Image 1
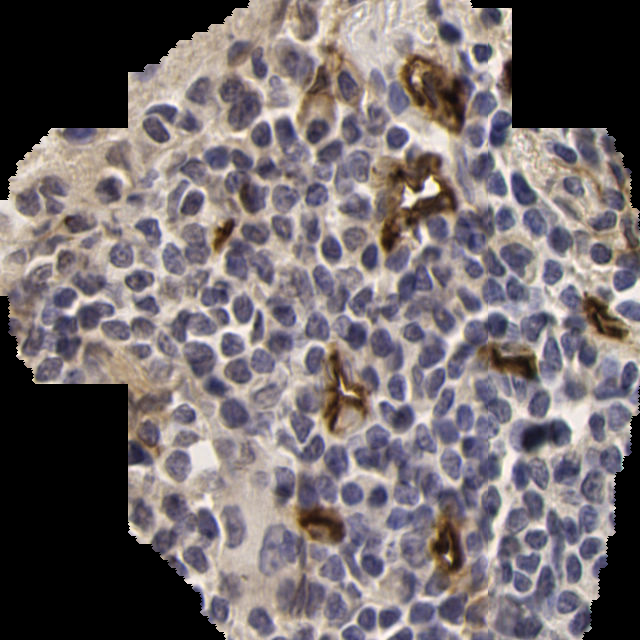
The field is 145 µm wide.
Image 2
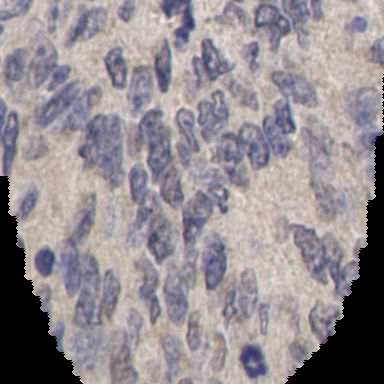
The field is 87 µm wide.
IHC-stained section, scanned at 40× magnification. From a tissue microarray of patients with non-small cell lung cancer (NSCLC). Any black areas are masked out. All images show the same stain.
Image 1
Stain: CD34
Tissue: immune cells
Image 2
Tissue: tumor